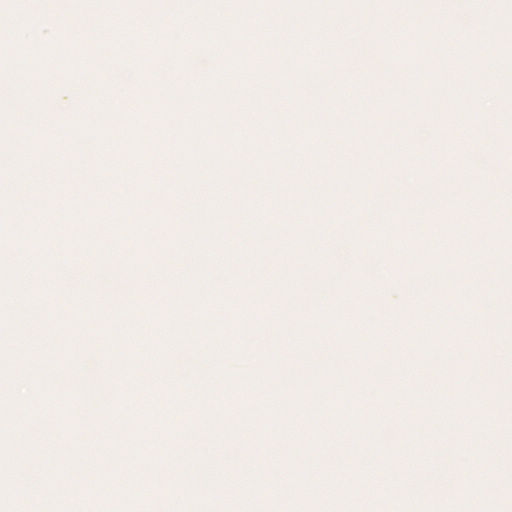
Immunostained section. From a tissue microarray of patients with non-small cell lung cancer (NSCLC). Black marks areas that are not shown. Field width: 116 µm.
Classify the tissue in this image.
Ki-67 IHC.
Background.